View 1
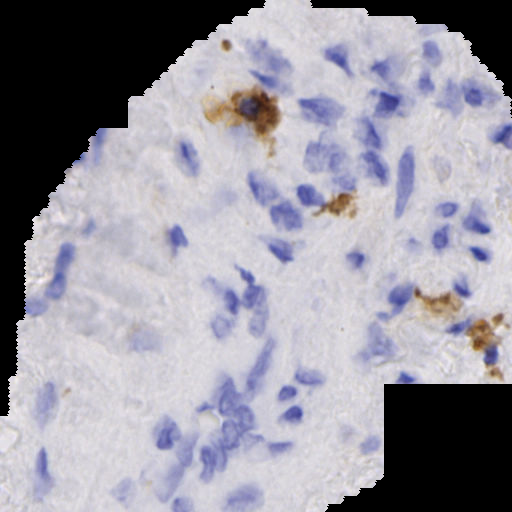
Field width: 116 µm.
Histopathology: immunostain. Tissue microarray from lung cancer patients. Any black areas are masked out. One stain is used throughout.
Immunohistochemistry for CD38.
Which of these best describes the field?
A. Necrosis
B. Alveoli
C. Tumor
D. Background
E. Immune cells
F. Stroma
F. Stroma
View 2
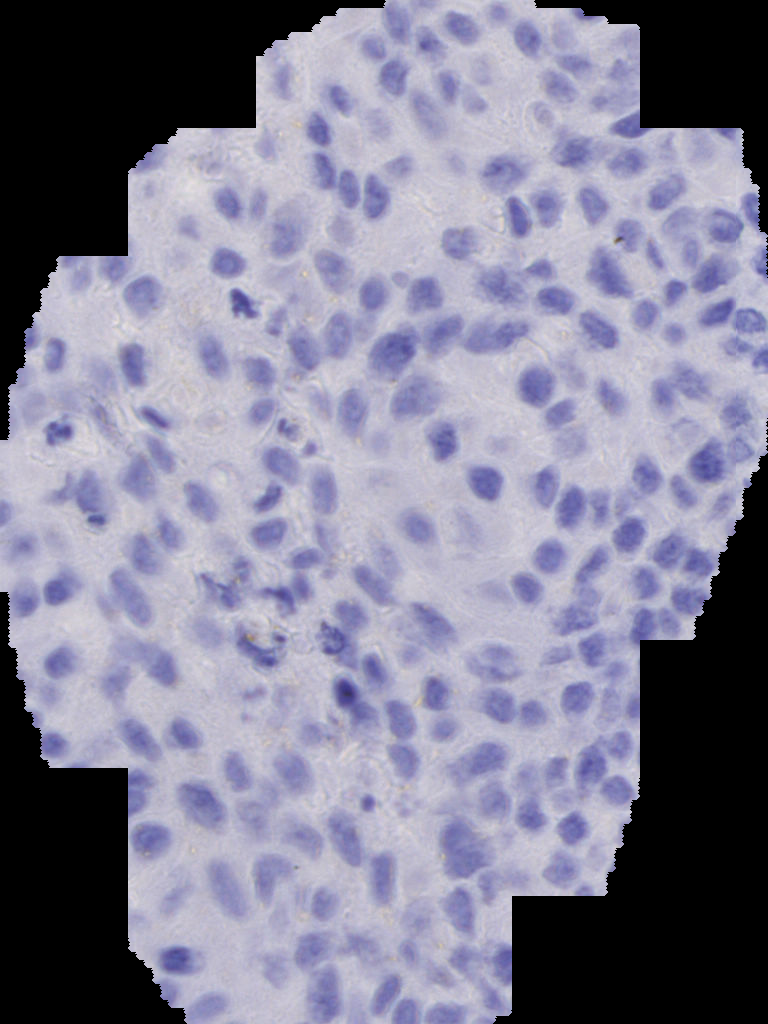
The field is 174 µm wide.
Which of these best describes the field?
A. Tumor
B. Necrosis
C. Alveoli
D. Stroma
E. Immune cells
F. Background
A. Tumor